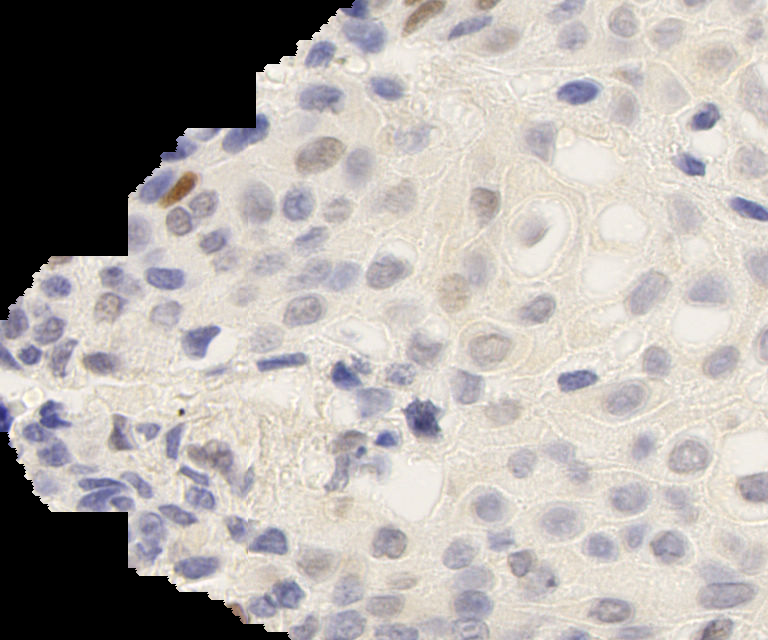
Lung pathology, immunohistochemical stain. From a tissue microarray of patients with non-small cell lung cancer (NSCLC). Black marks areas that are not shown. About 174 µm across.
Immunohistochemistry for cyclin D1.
{"tissue": "tumor"}